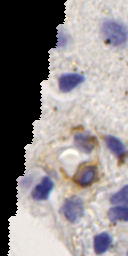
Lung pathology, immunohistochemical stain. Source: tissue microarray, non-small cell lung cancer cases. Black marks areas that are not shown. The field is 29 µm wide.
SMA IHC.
{"tissue": "alveoli"}